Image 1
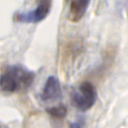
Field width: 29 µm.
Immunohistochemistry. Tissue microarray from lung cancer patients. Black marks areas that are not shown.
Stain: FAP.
Predominantly alveoli.
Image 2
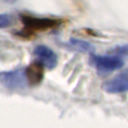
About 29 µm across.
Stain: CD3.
The region was marked as alveoli.